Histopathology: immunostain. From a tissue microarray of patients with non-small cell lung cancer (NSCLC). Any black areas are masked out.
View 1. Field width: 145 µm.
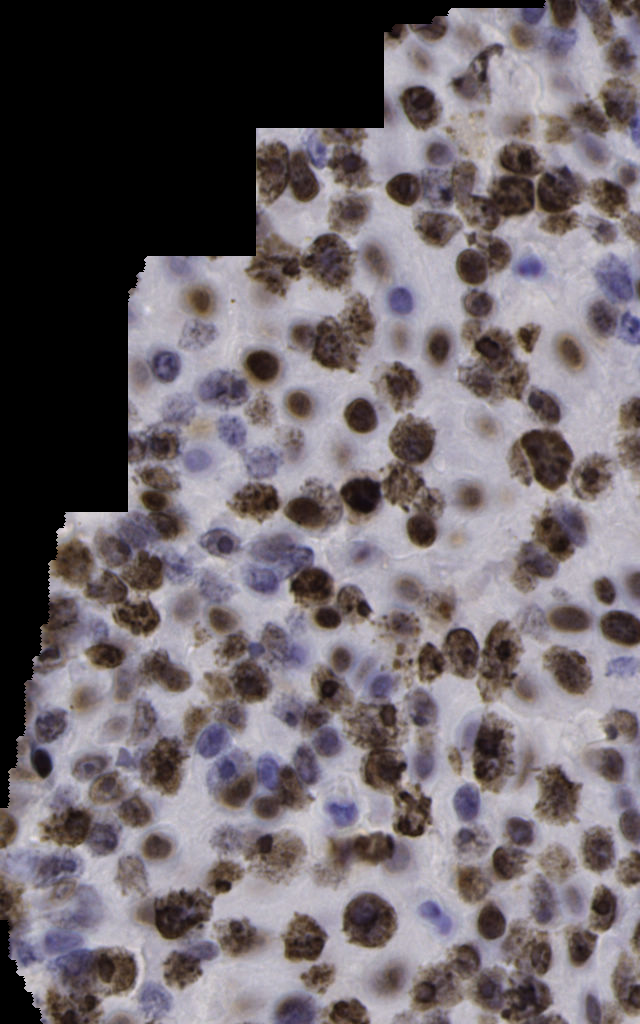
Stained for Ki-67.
{"tissue": "tumor"}
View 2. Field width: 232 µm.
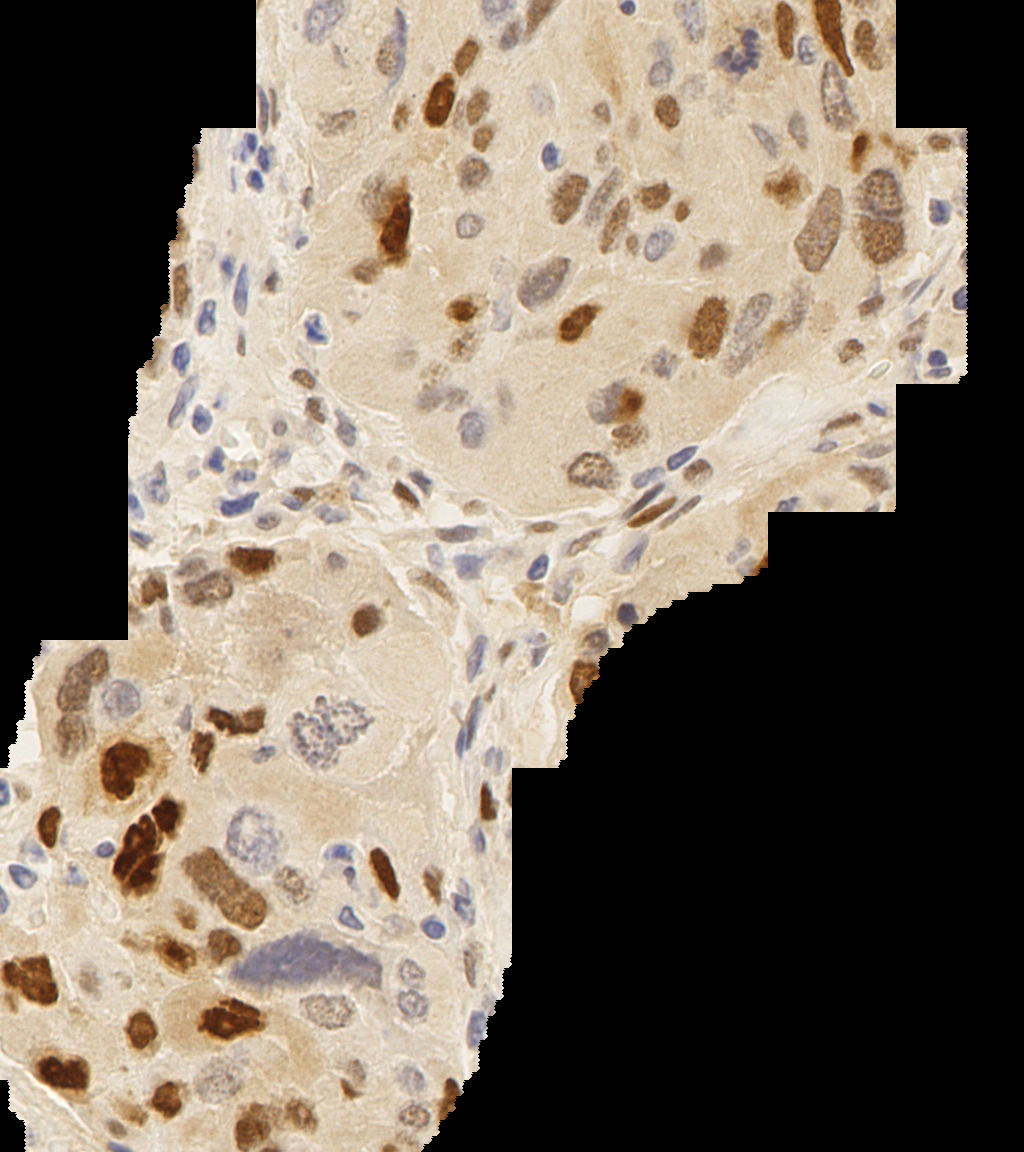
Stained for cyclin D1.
{"tissue": "tumor"}
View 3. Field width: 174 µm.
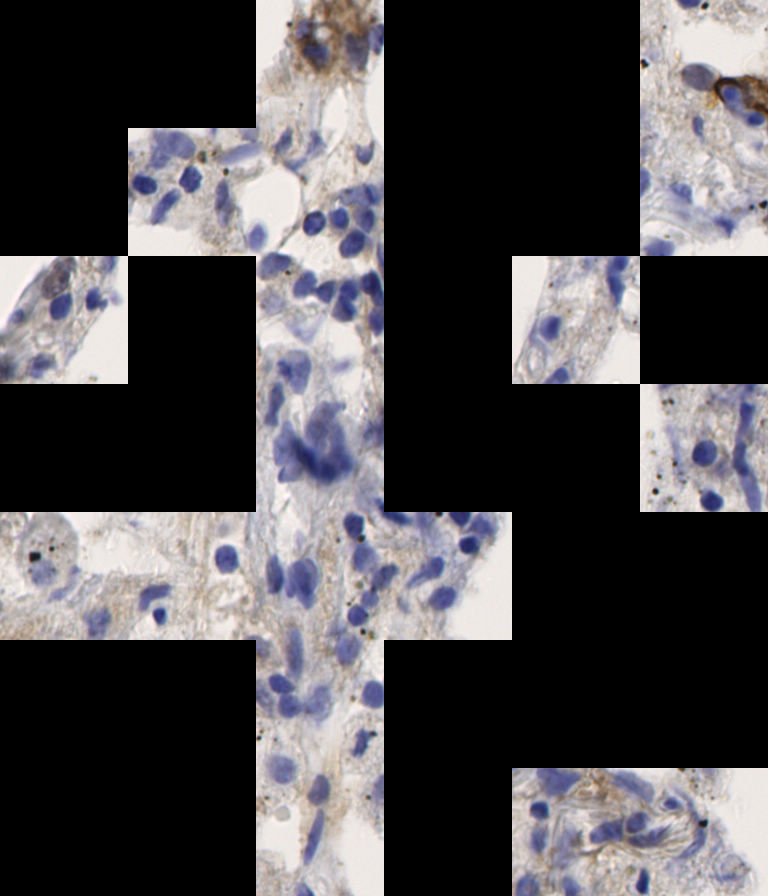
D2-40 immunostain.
{"tissue": "alveoli"}